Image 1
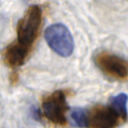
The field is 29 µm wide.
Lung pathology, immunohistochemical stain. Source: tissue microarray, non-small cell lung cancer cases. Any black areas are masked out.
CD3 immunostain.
The region was marked as alveolar tissue.
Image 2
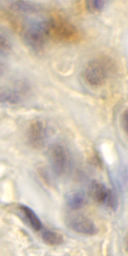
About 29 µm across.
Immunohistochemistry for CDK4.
Predominantly alveolar tissue.